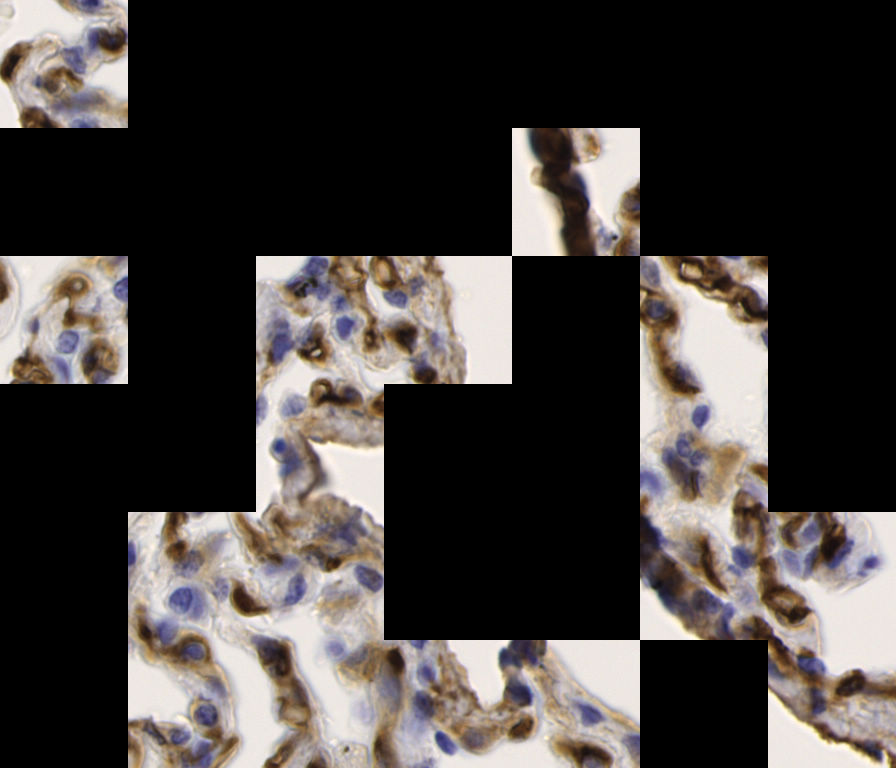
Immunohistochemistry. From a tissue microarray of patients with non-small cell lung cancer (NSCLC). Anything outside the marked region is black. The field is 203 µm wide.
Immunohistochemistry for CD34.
The region was marked as alveolar tissue.